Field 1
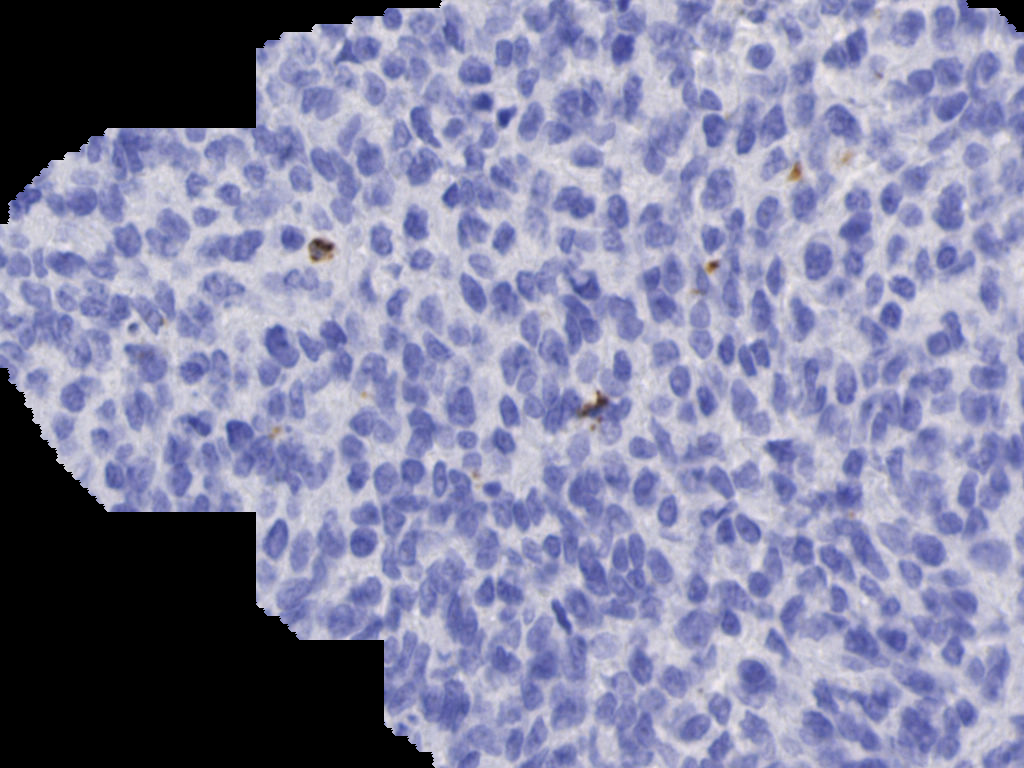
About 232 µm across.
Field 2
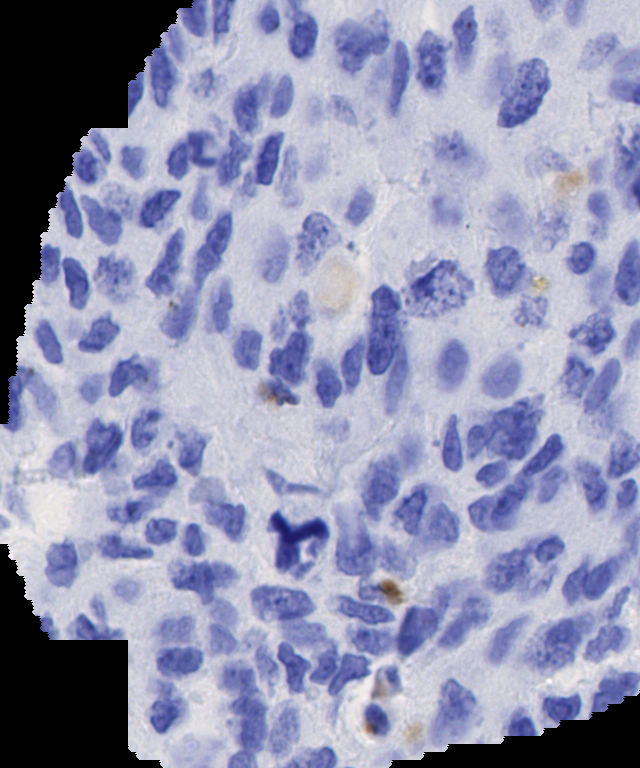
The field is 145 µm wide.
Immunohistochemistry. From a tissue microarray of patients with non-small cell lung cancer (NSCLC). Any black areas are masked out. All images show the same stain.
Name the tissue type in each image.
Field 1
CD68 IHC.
Tumor cells.
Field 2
Tumor cells.